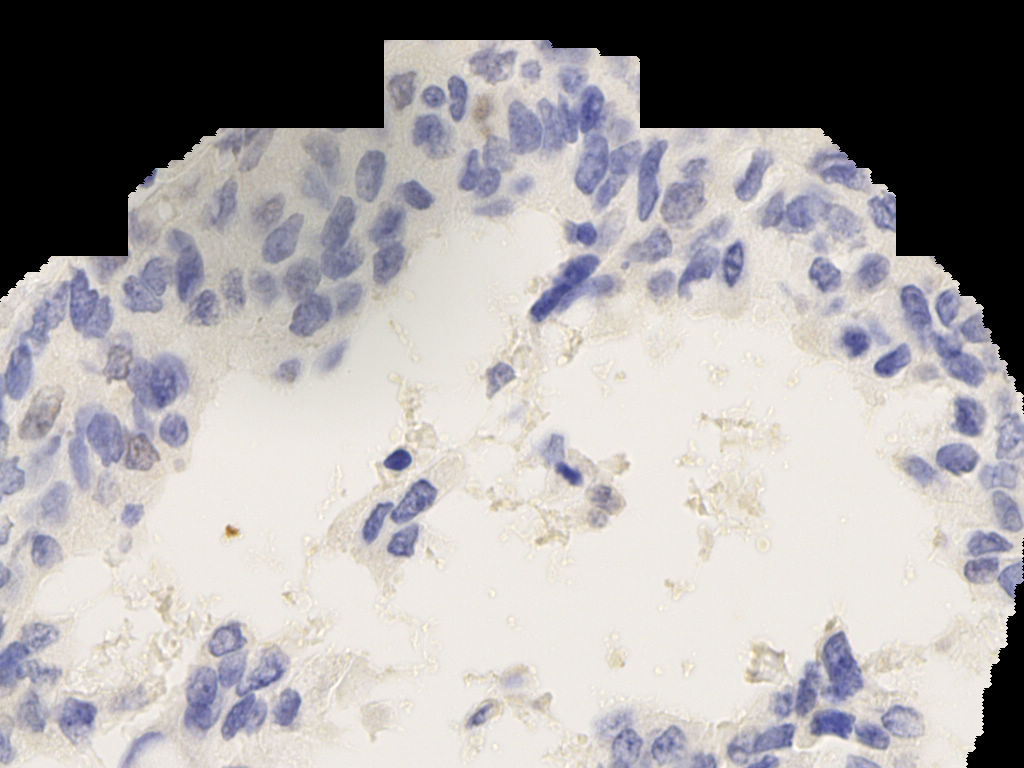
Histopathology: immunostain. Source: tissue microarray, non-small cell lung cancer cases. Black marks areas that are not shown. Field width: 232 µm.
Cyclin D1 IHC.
This field shows tumor tissue.